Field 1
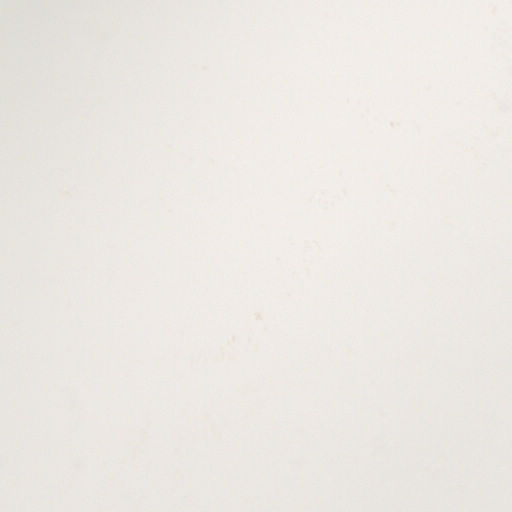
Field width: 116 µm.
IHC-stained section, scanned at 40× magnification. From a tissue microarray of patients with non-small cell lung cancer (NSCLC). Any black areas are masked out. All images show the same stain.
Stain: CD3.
Labeled "background".
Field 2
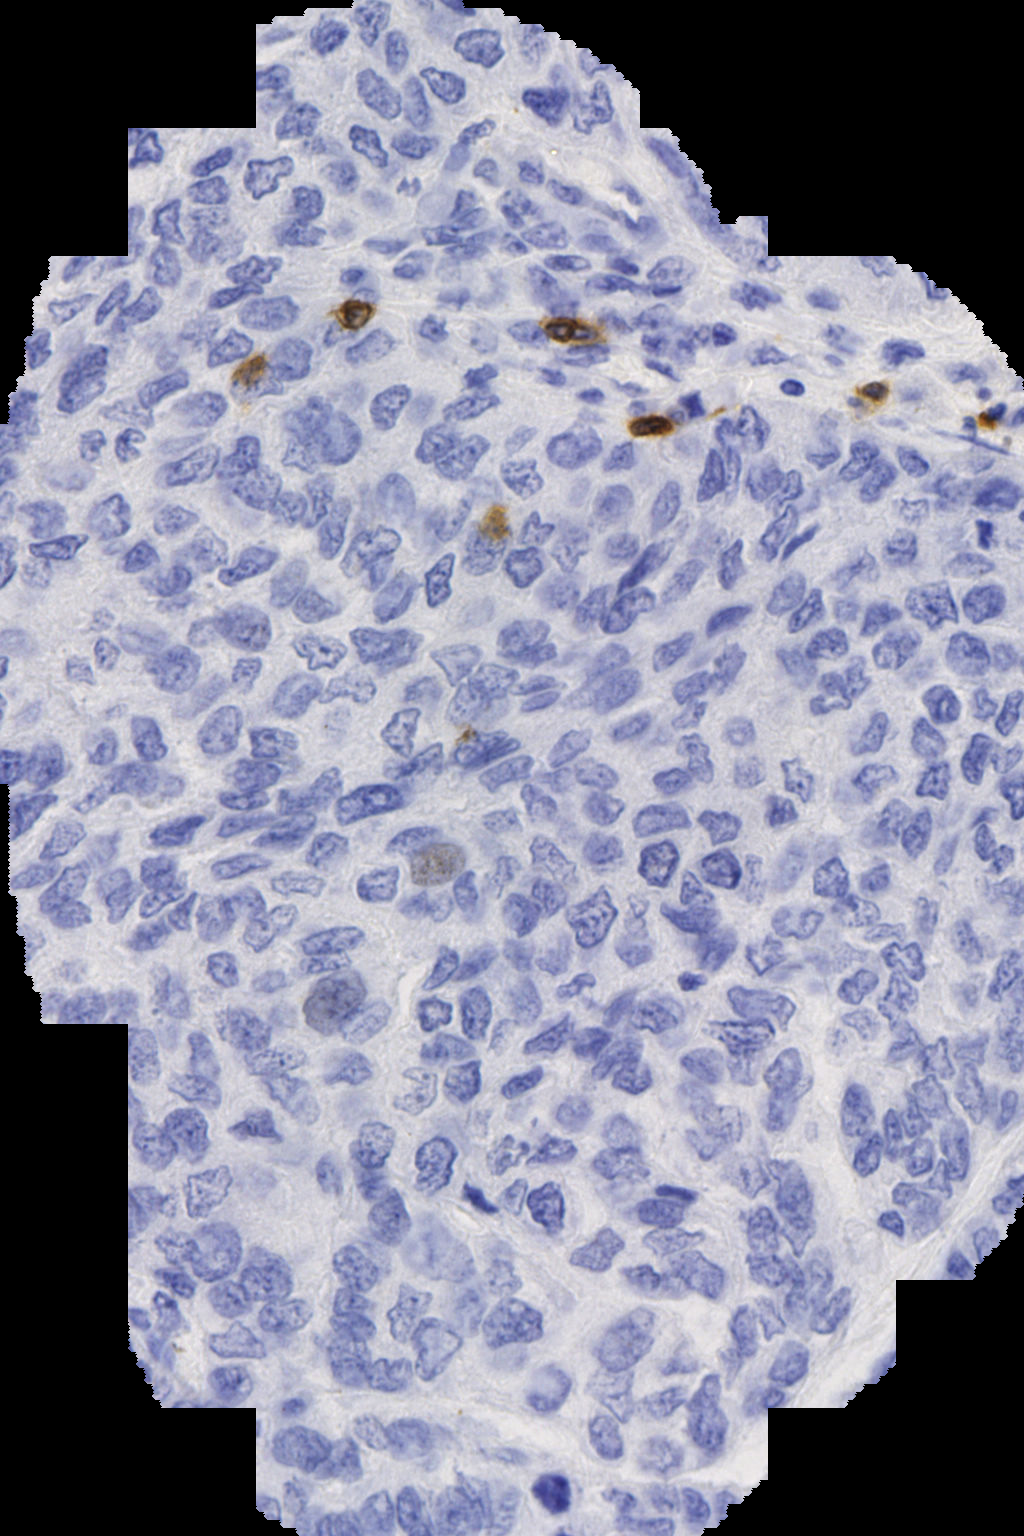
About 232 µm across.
Tumor cells.
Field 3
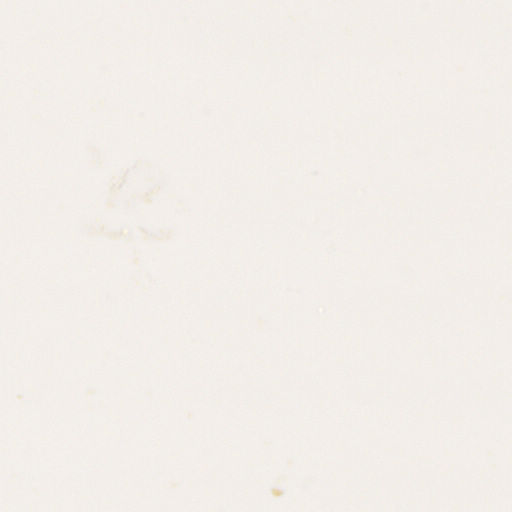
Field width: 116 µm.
Labeled "background".
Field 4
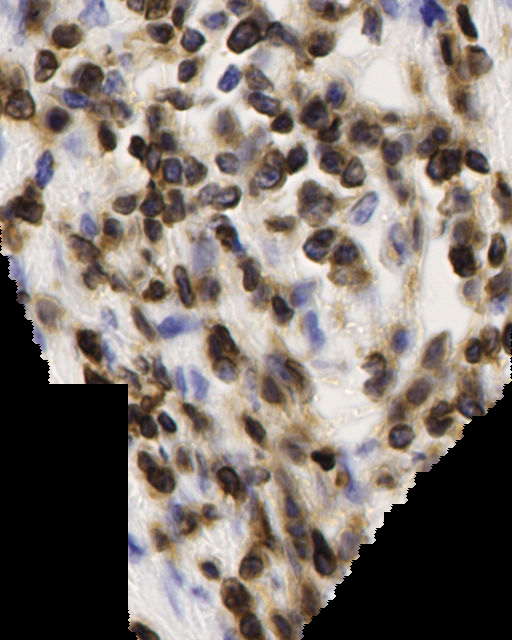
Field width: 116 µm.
The region was marked as immune cells.